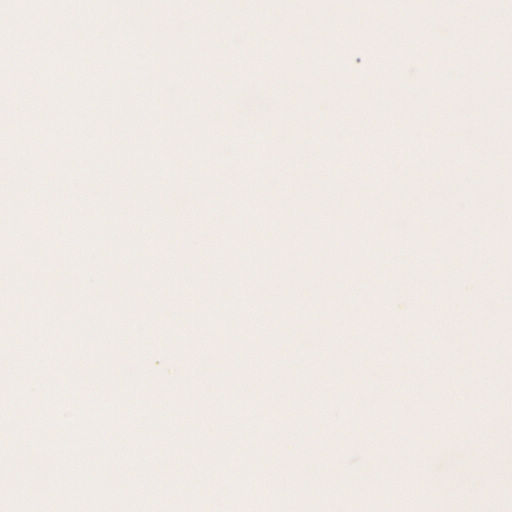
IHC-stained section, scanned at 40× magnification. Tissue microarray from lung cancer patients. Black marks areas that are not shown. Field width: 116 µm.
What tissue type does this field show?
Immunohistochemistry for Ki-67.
Background.